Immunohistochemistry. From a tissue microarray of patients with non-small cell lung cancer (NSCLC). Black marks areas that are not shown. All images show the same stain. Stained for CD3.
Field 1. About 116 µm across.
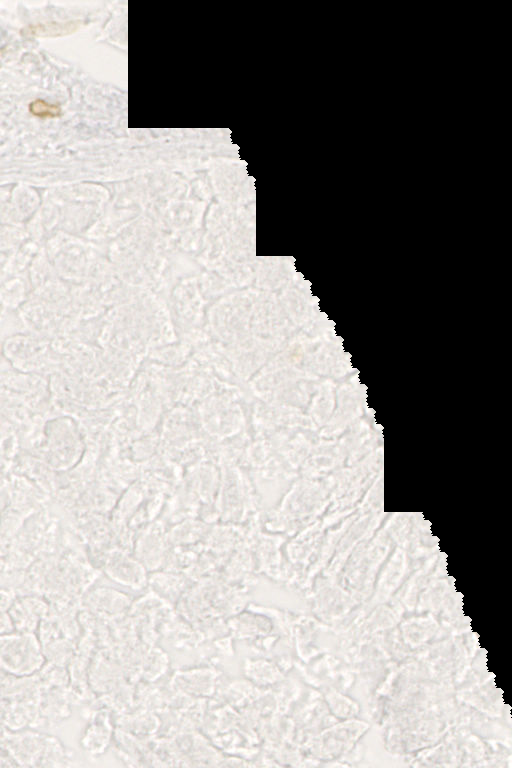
Tissue: necrosis
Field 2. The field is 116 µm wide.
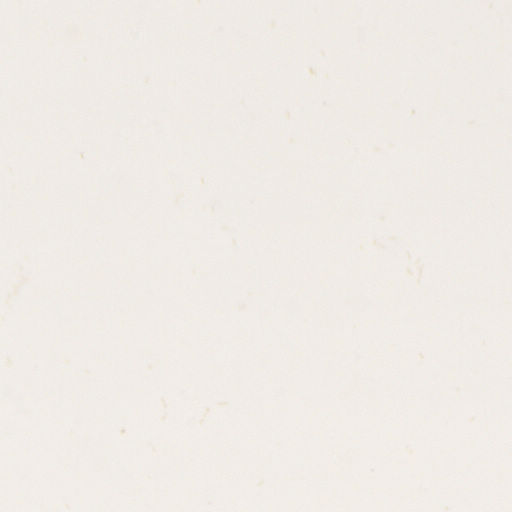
Tissue: background
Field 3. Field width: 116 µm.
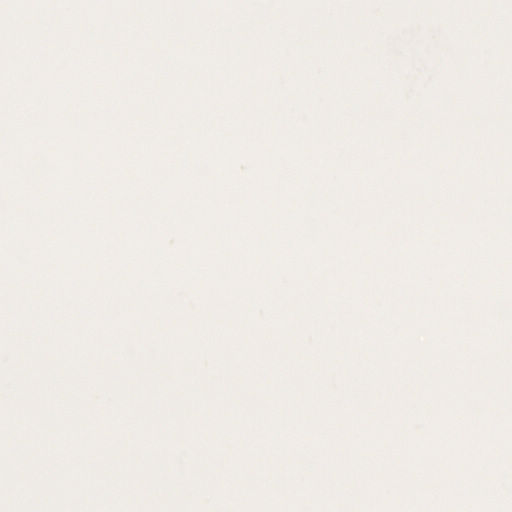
Tissue: background